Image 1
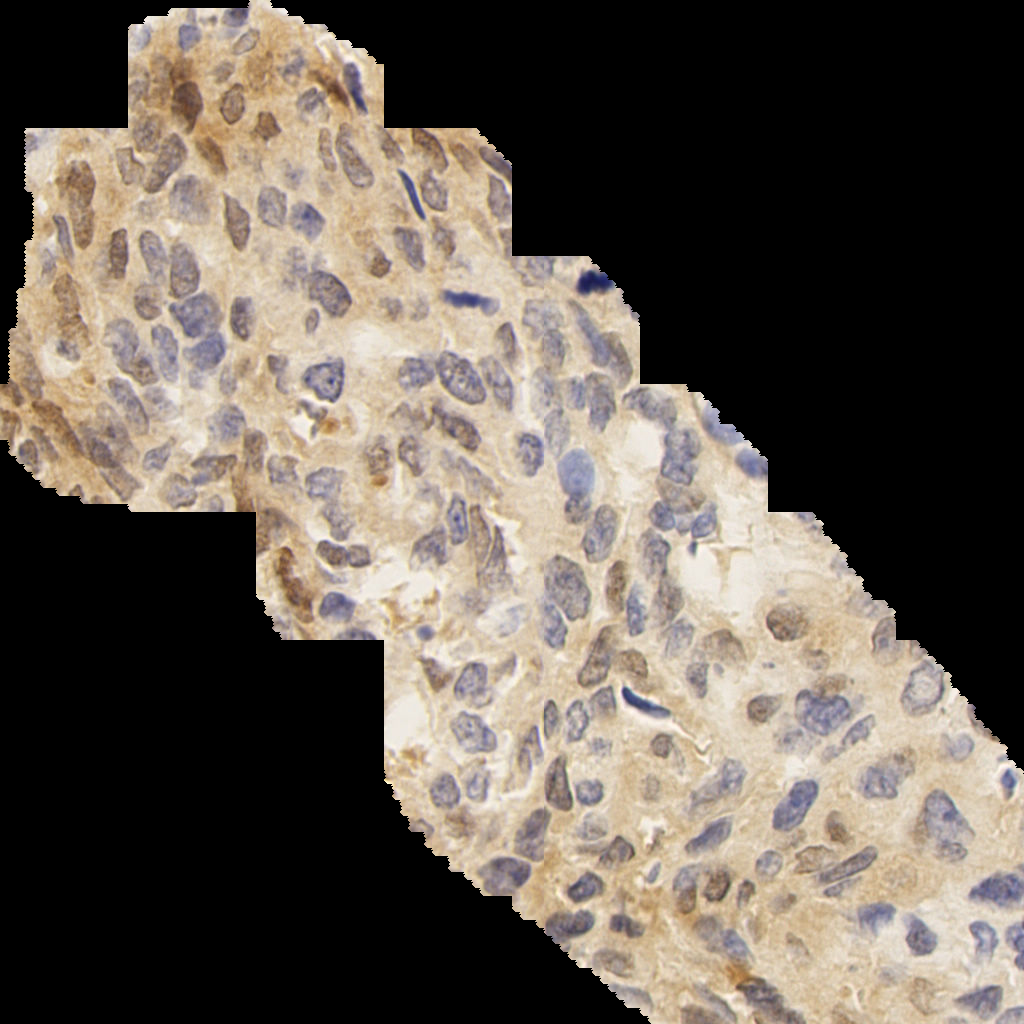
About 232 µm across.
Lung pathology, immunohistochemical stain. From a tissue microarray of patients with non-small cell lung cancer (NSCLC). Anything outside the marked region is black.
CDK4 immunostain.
The region was marked as tumor cells.
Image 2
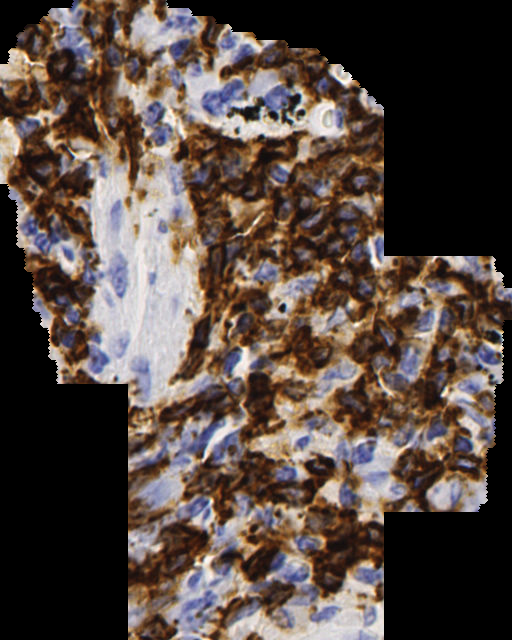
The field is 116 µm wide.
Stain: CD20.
The region was marked as immune cells.